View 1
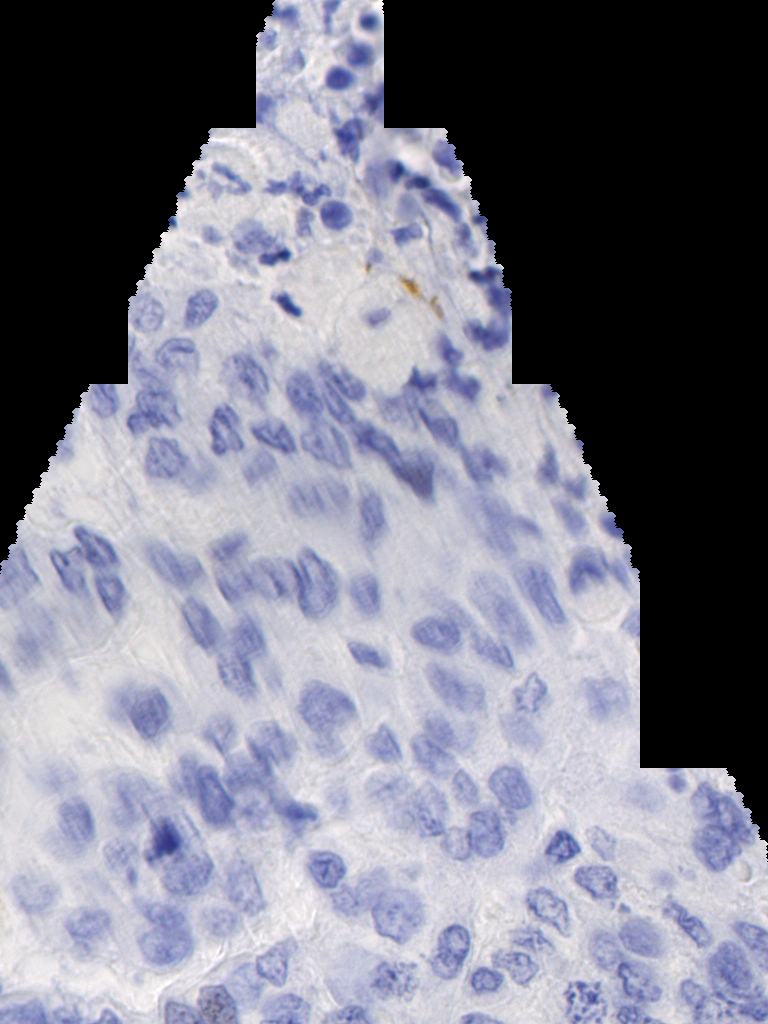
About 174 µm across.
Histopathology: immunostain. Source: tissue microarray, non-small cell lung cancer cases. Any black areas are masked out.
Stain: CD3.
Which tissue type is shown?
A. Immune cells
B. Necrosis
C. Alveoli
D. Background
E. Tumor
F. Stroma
E. Tumor
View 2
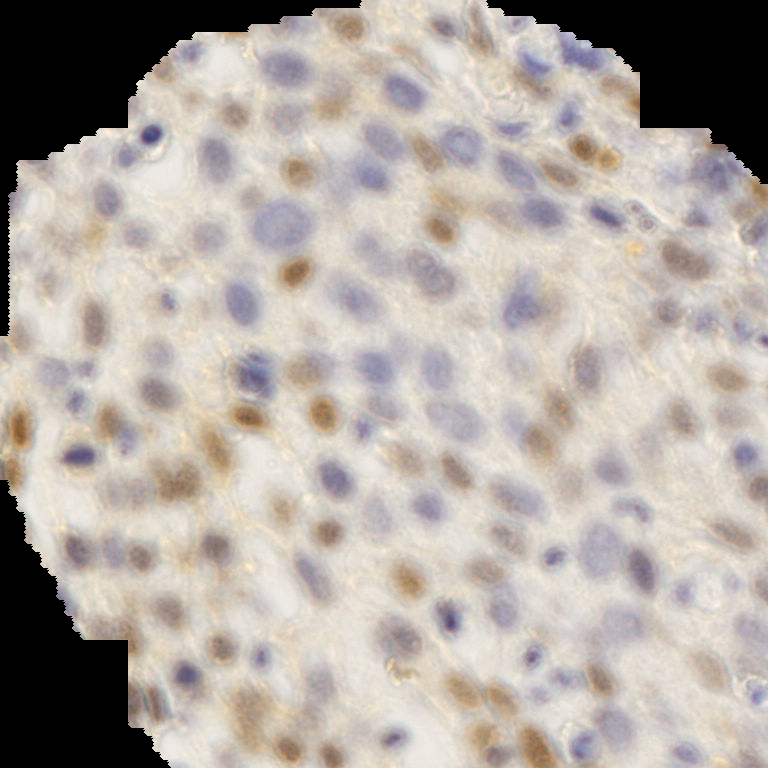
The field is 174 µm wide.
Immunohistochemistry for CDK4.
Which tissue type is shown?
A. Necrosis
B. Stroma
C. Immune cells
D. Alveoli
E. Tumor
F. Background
E. Tumor